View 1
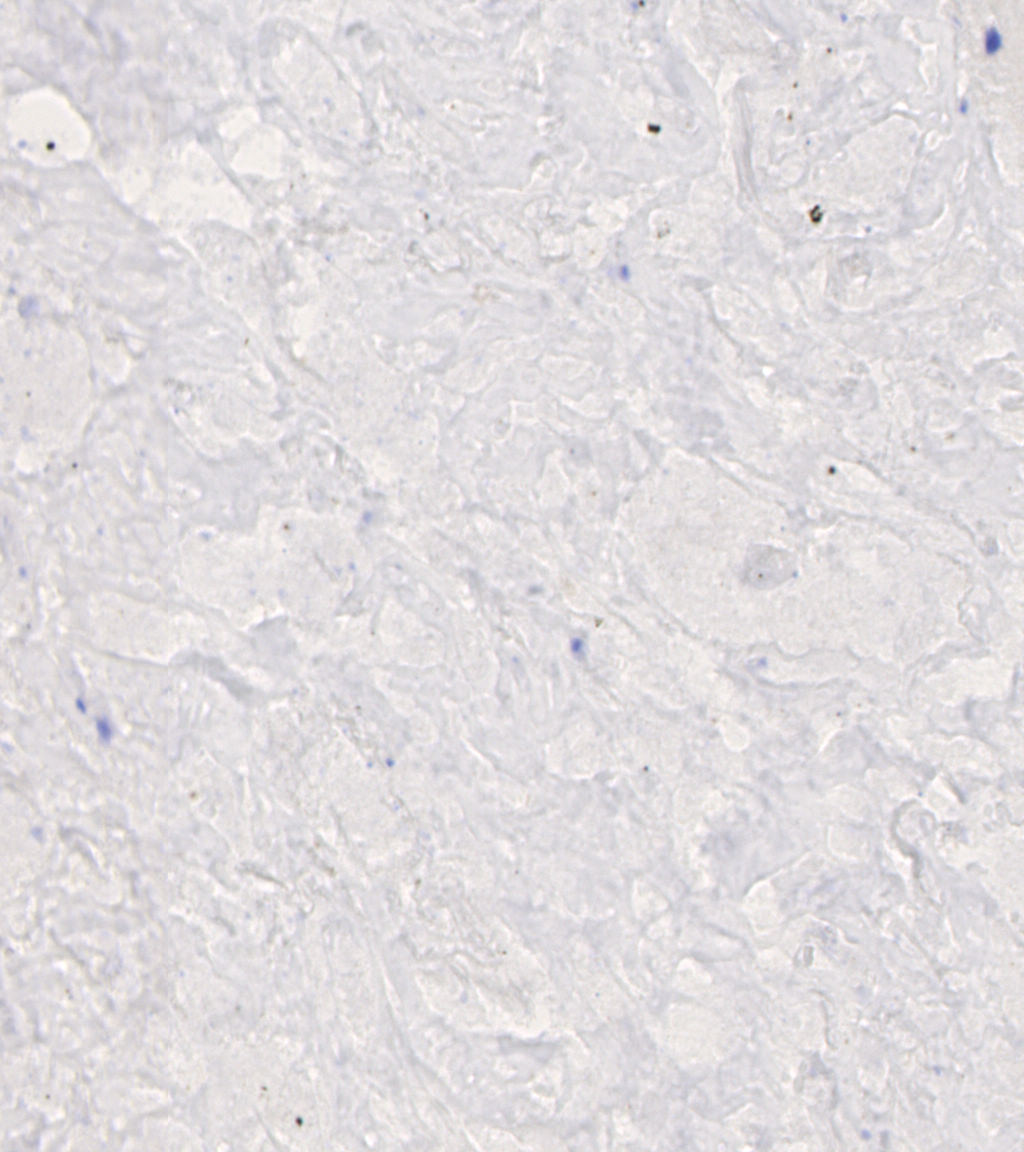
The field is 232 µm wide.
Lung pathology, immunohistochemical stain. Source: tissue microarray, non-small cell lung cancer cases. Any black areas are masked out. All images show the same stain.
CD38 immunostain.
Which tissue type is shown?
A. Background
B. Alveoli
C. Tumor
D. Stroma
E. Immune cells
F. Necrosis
F. Necrosis
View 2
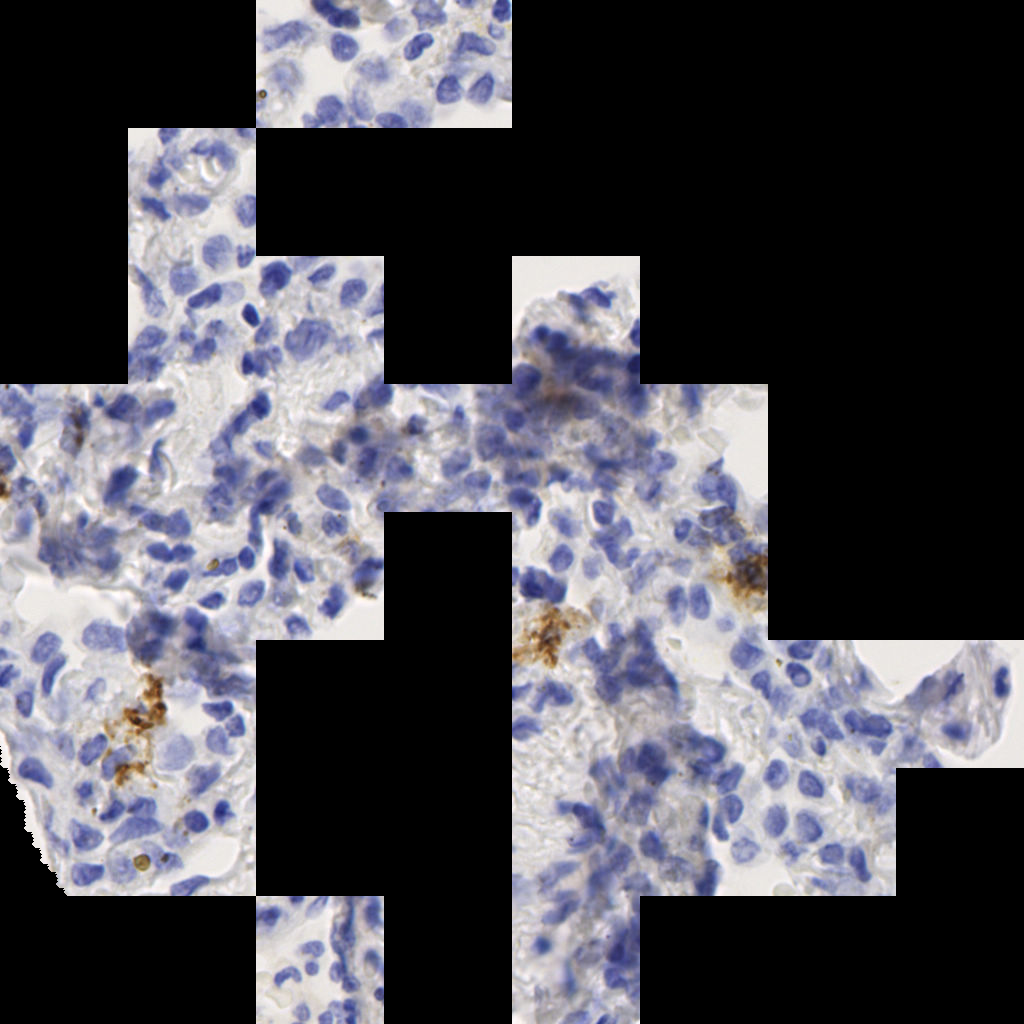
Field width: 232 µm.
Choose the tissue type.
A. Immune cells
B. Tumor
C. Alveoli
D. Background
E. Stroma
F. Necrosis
C. Alveoli